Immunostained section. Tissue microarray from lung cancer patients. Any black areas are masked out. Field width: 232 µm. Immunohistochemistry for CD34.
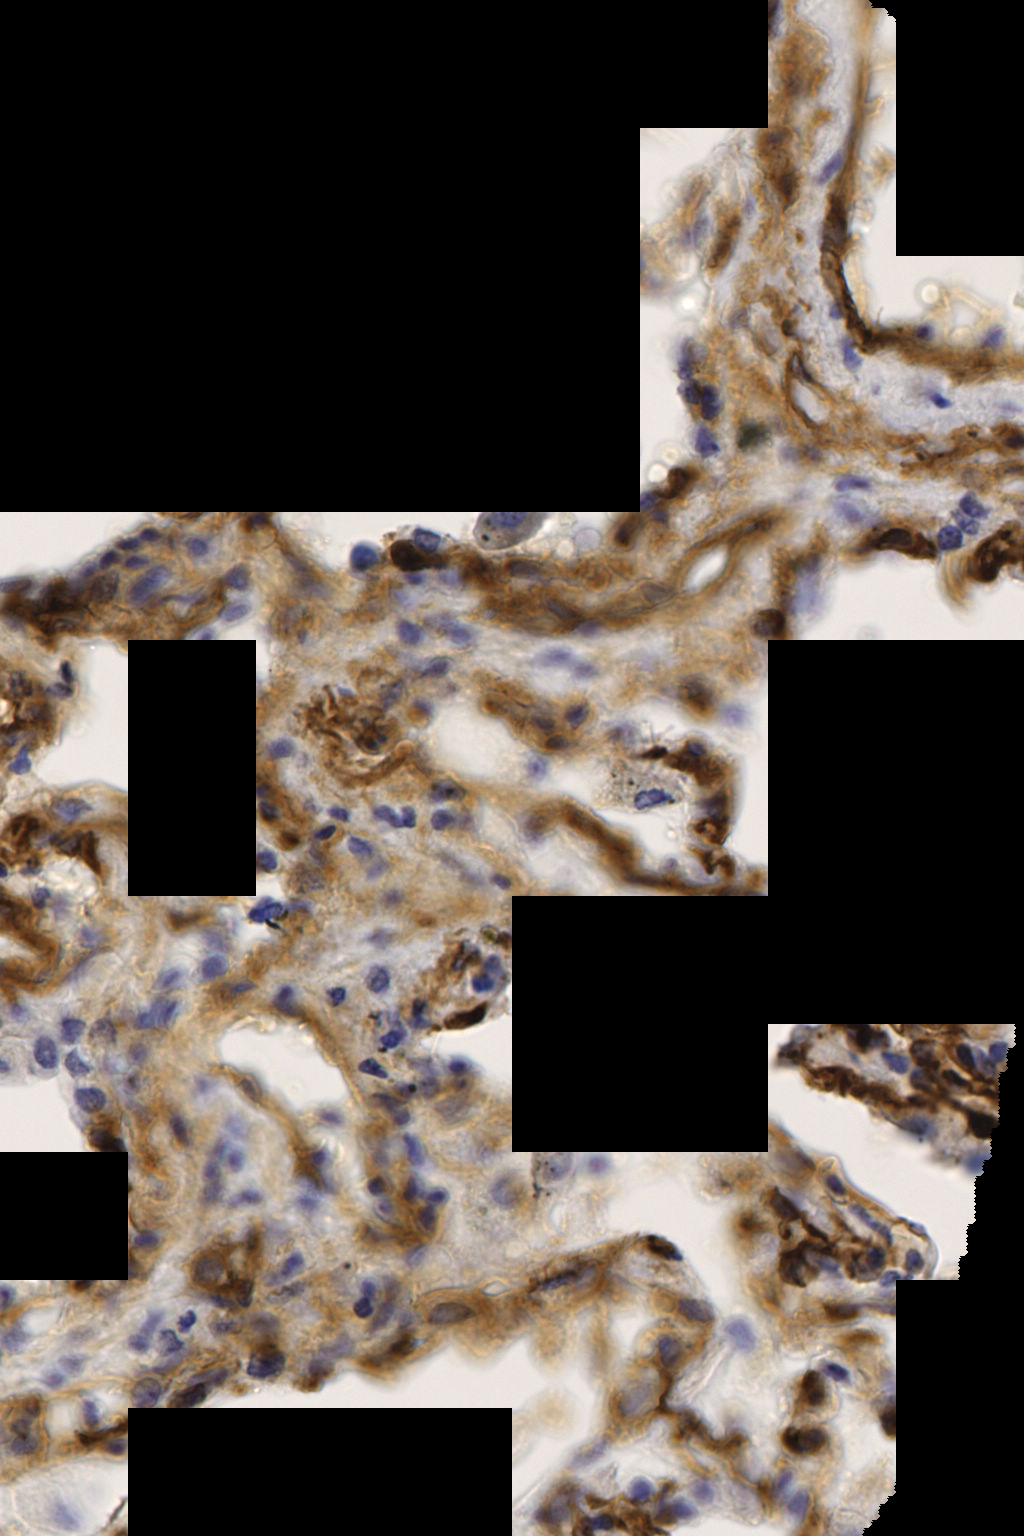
Predominantly alveolar tissue.